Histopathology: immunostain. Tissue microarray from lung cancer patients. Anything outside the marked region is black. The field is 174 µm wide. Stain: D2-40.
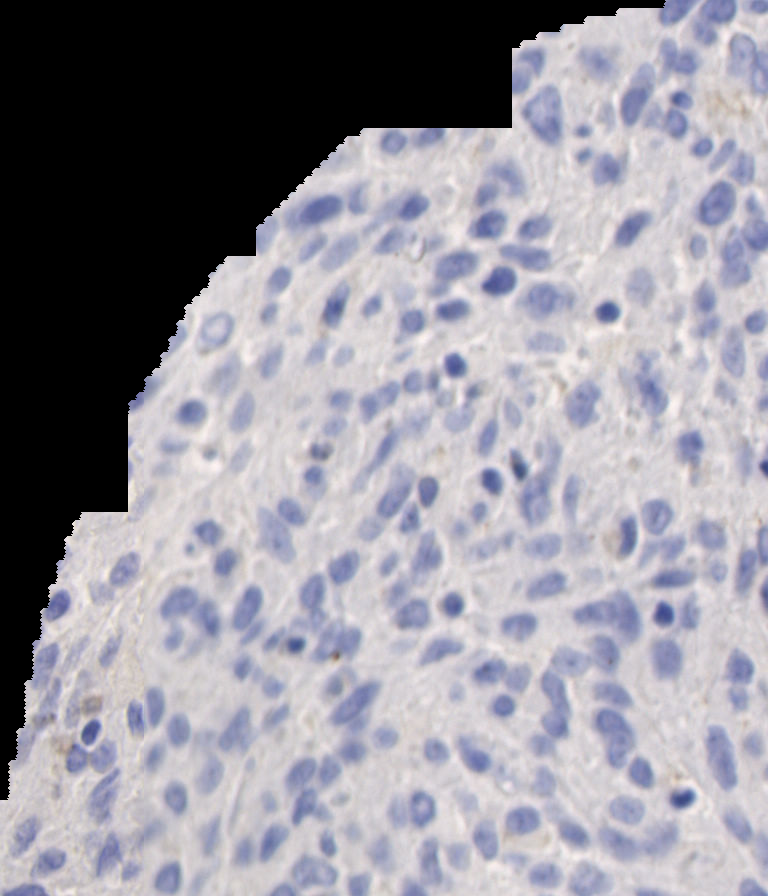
Tissue: tumor